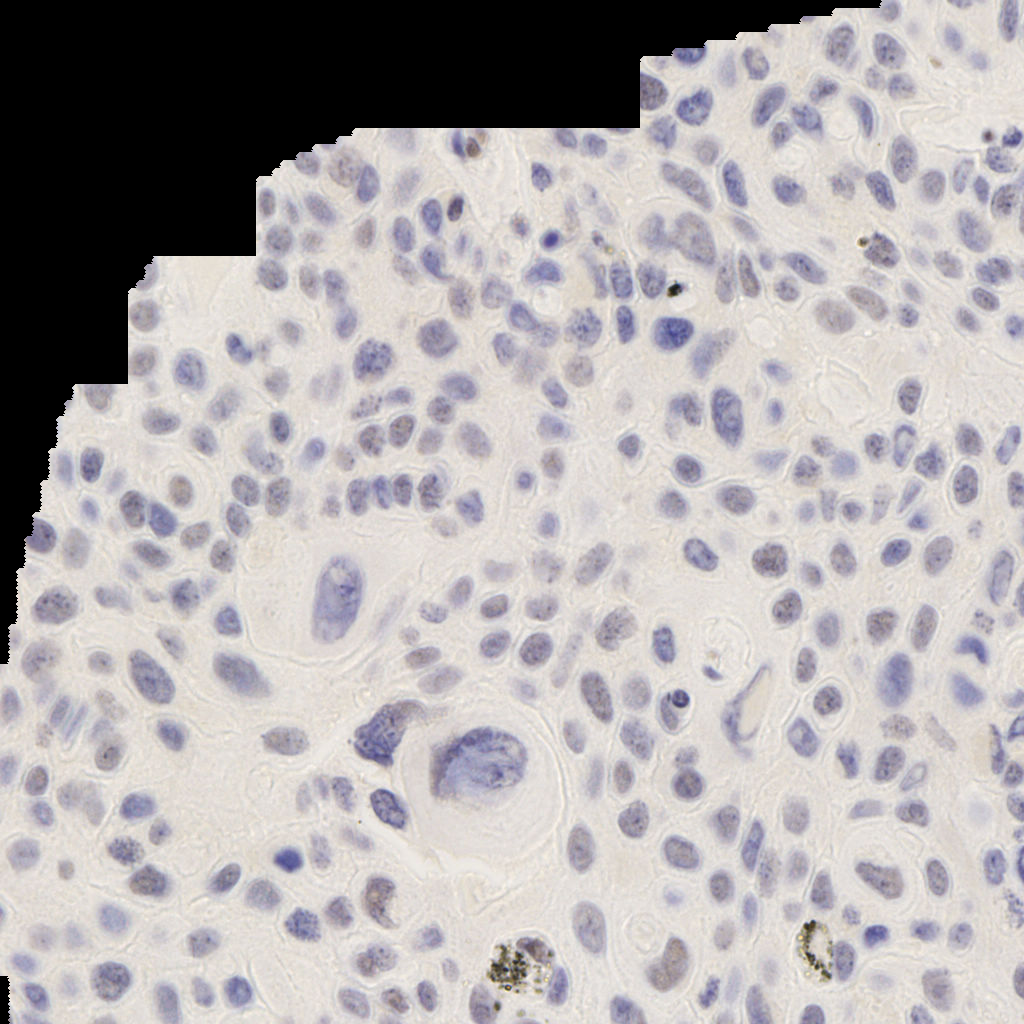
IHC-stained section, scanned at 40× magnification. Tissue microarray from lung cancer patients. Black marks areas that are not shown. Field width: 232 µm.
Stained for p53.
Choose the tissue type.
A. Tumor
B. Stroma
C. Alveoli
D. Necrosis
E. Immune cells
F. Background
A. Tumor